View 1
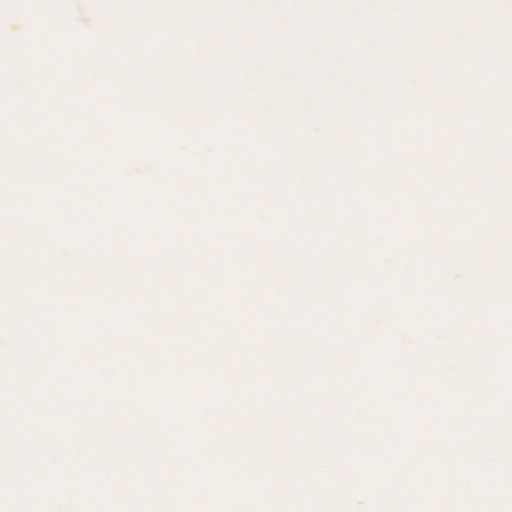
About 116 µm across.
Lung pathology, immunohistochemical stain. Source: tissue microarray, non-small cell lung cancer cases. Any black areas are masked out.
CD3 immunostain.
Background.
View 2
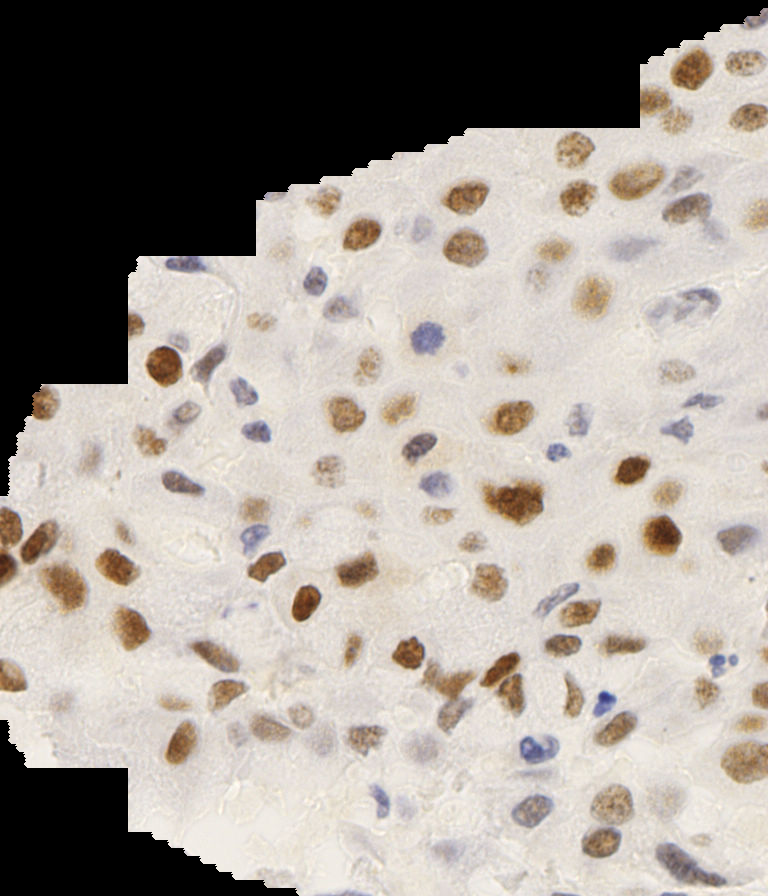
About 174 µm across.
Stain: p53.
Tumor cells.
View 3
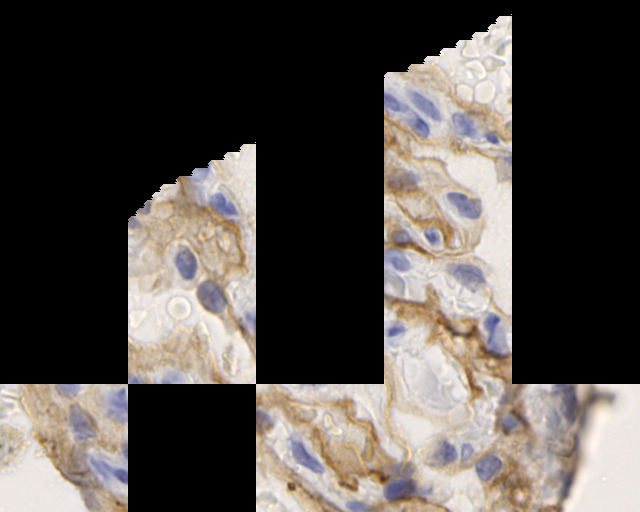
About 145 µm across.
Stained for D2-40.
The region was marked as alveoli.
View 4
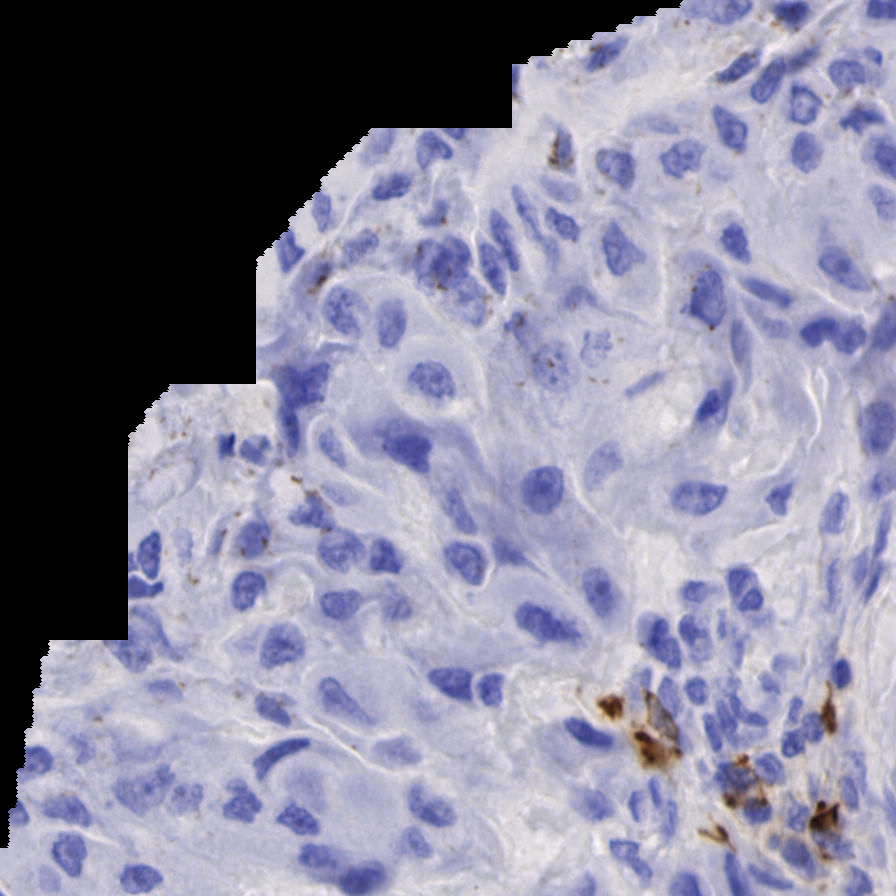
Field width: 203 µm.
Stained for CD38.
The field consists mainly of tumor cells.